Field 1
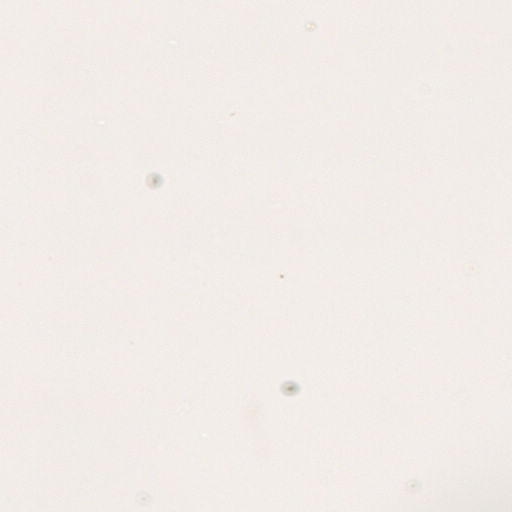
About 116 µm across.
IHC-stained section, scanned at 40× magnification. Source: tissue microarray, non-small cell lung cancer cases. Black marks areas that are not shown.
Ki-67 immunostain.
Tissue type: background.
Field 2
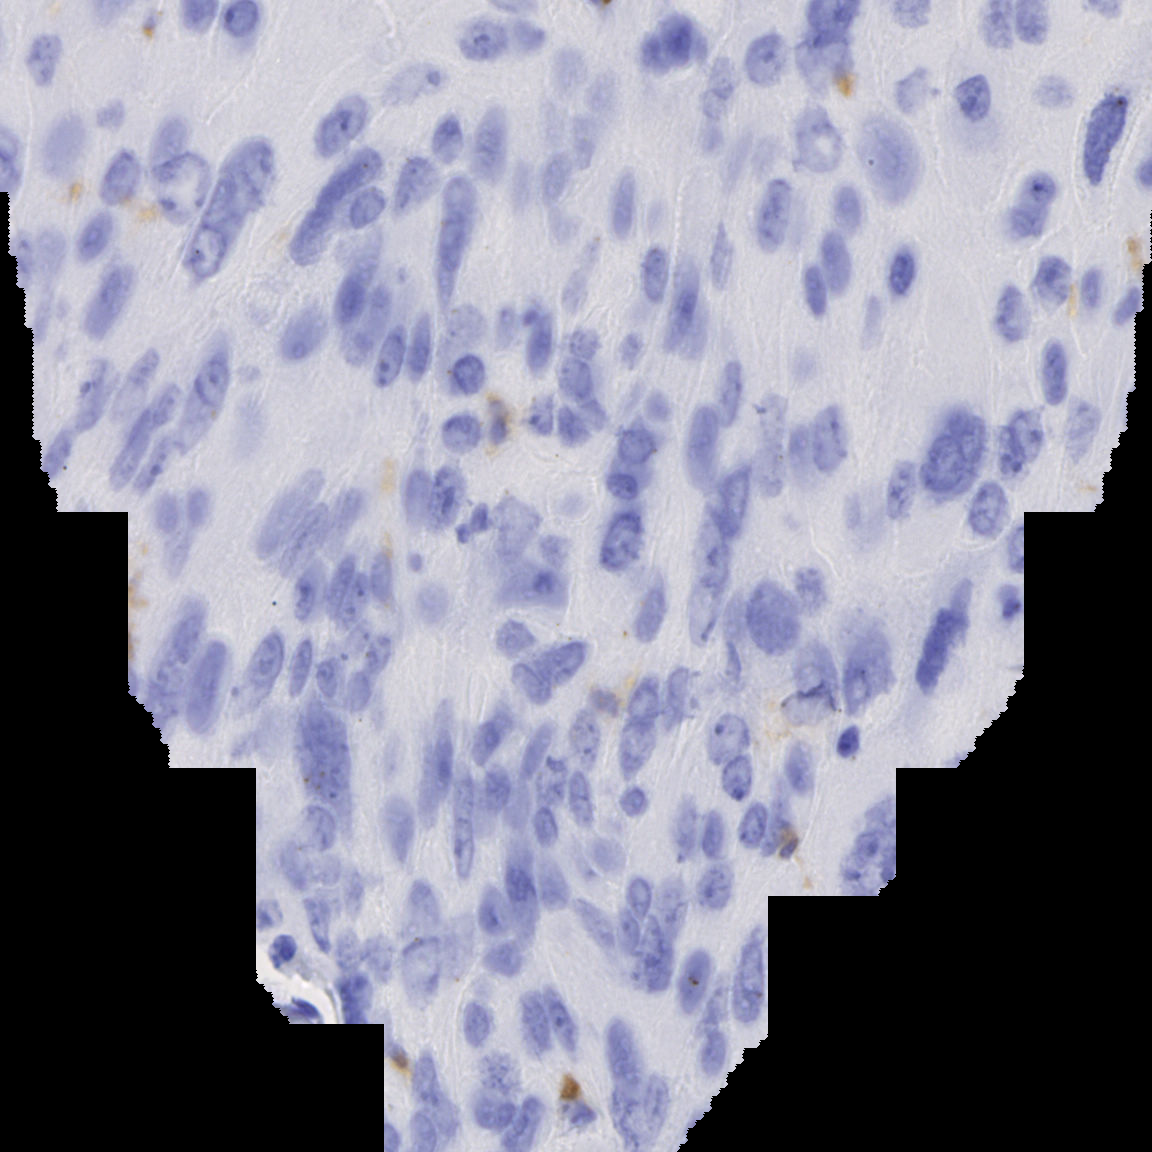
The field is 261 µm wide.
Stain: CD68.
The field consists mainly of tumor.
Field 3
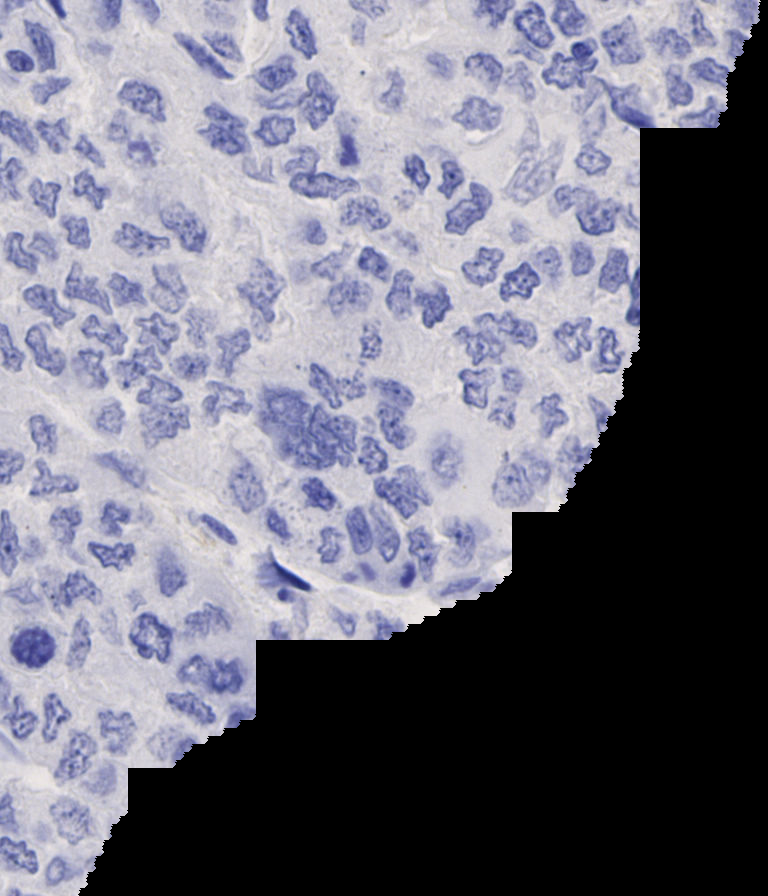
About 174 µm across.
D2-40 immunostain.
Tissue type: tumor.